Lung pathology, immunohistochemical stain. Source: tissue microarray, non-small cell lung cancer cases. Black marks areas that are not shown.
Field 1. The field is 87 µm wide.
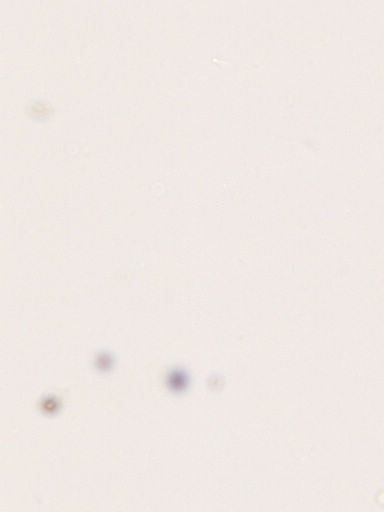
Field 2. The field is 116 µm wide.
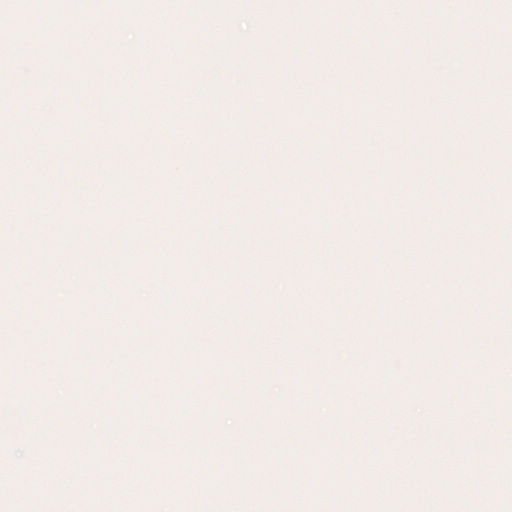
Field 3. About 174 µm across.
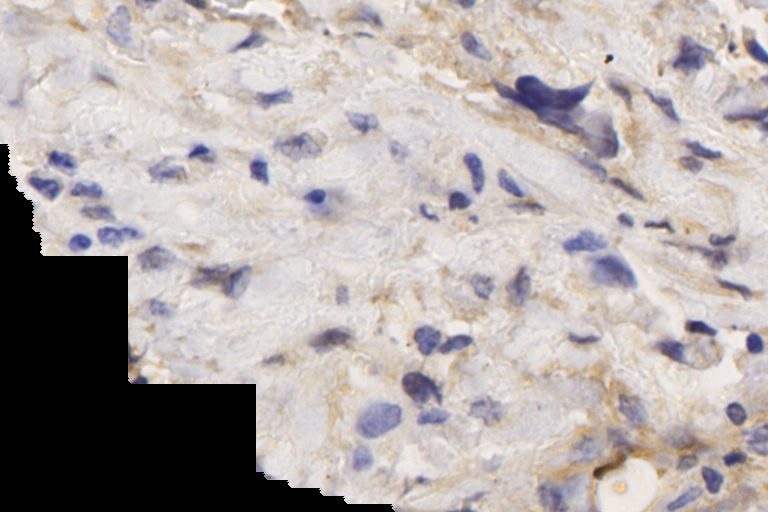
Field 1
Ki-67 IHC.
{"tissue": "background"}
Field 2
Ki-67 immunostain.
{"tissue": "background"}
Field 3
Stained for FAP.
{"tissue": "stroma"}